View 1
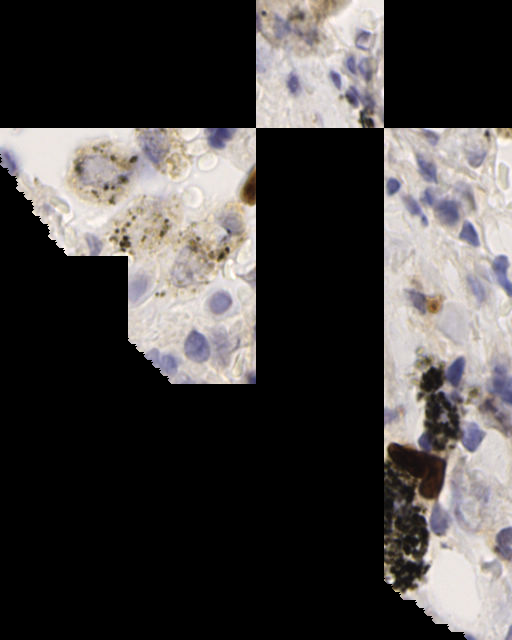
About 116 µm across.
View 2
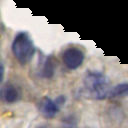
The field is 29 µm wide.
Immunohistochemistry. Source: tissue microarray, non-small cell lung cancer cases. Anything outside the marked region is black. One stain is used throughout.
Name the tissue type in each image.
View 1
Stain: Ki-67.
Alveoli.
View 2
Alveoli.